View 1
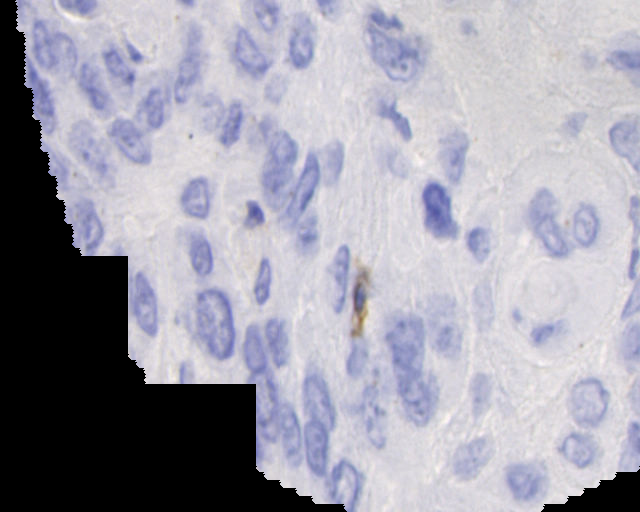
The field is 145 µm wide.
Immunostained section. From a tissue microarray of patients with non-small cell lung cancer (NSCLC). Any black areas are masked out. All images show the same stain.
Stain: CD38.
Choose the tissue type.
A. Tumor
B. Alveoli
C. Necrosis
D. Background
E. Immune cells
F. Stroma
A. Tumor
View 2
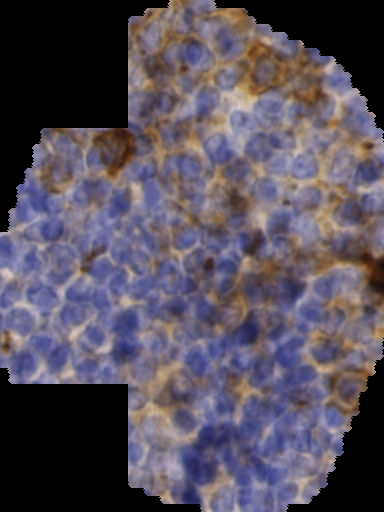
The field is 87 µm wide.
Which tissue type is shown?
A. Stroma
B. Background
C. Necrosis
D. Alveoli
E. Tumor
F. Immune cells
F. Immune cells